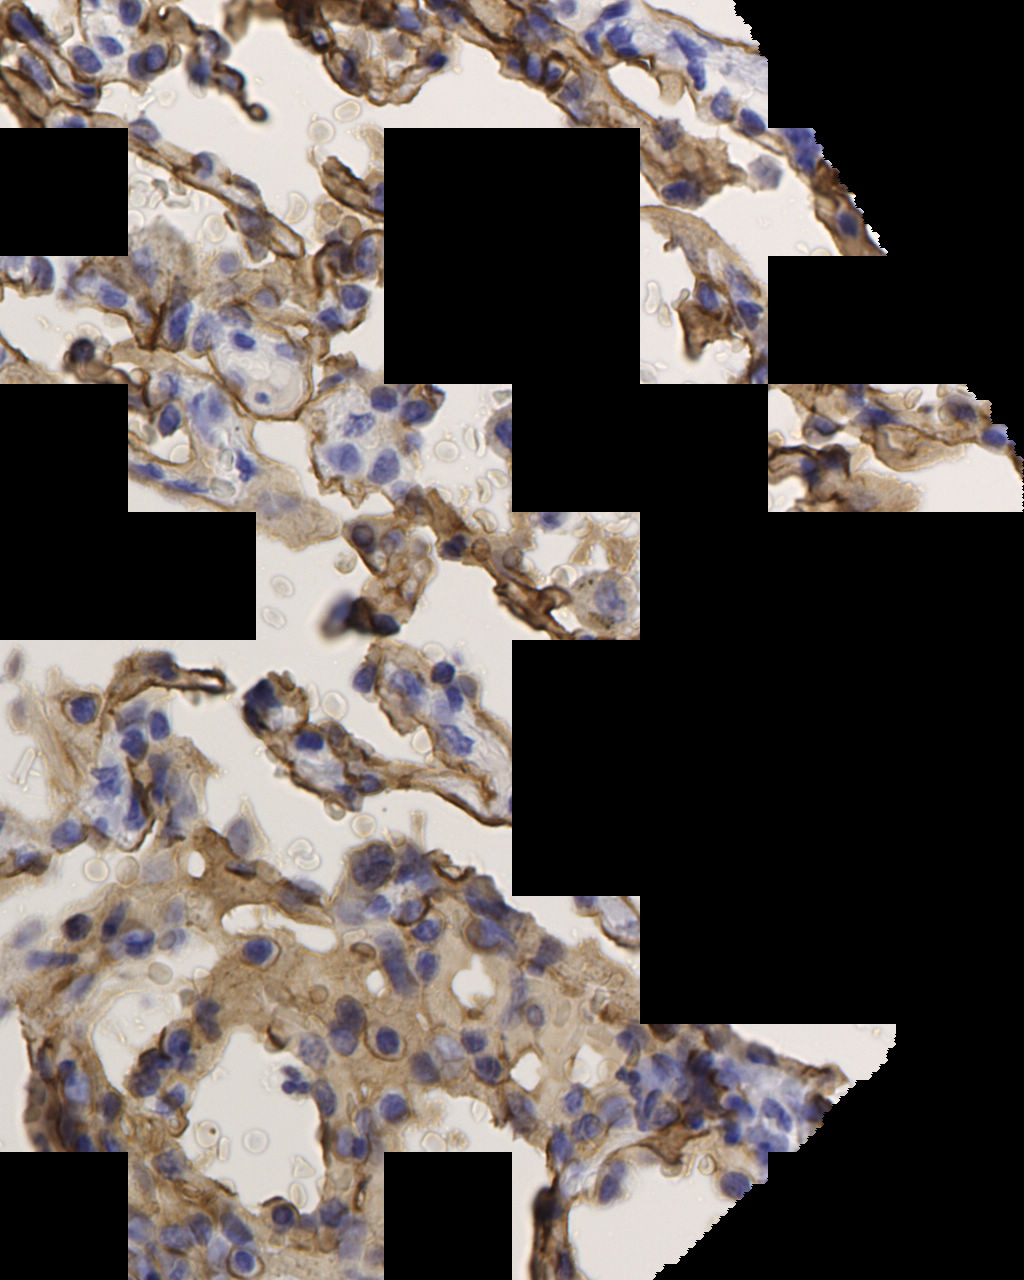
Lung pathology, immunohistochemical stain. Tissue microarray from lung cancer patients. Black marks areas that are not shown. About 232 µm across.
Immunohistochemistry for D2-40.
The field consists mainly of alveolar tissue.